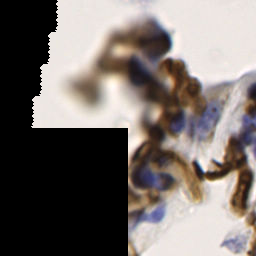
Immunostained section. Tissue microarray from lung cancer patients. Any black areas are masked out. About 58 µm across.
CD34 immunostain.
The field consists mainly of alveolar tissue.